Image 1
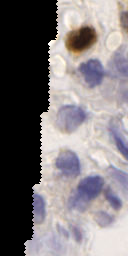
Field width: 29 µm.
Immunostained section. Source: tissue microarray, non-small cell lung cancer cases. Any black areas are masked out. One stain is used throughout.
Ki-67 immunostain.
Alveoli.
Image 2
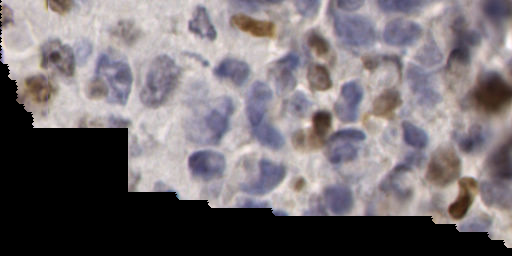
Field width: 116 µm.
The field consists mainly of tumor cells.
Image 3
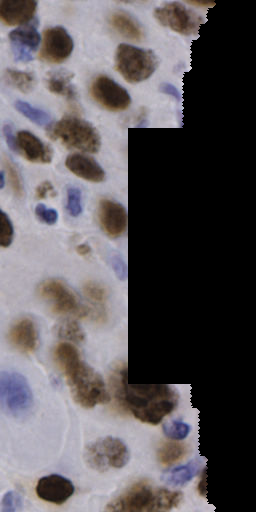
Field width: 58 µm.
Tissue type: tumor cells.
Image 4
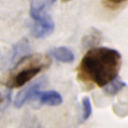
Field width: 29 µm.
This field shows alveoli.